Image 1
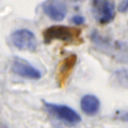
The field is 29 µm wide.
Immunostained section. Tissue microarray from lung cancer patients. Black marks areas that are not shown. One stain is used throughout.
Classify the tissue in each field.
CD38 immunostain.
Alveoli.
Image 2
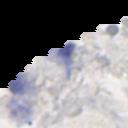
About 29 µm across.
Alveoli.